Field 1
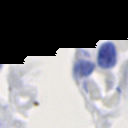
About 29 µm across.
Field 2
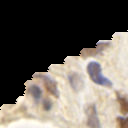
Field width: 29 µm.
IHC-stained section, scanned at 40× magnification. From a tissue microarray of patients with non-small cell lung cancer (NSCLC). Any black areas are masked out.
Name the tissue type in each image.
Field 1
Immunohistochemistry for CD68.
Alveolar tissue.
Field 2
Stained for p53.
Alveolar tissue.